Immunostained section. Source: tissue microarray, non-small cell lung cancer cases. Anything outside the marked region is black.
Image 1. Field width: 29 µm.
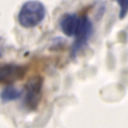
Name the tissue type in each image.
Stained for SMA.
Alveolar tissue.
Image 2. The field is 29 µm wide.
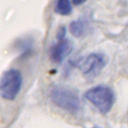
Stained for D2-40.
Alveolar tissue.
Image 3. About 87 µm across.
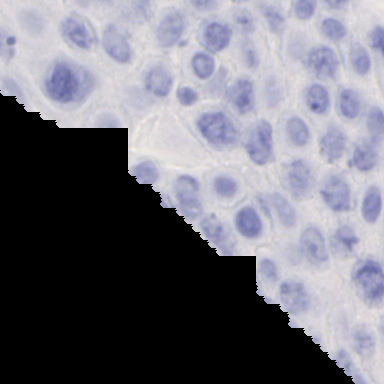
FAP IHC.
Tumor.
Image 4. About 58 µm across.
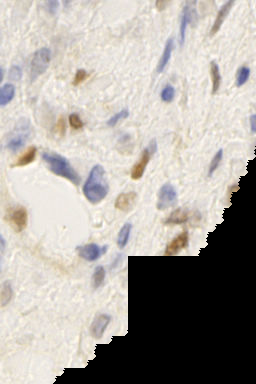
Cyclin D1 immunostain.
Stromal tissue.
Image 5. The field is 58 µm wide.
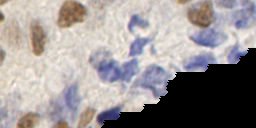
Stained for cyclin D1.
Tumor.
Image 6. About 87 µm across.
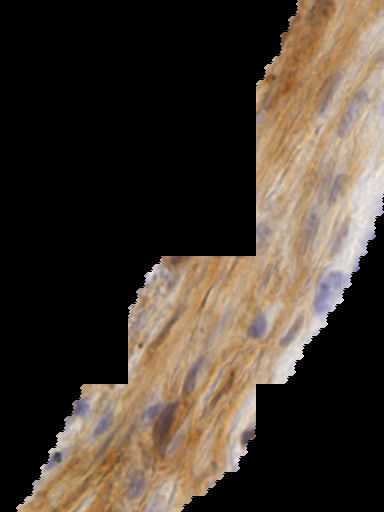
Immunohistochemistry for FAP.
Stromal tissue.